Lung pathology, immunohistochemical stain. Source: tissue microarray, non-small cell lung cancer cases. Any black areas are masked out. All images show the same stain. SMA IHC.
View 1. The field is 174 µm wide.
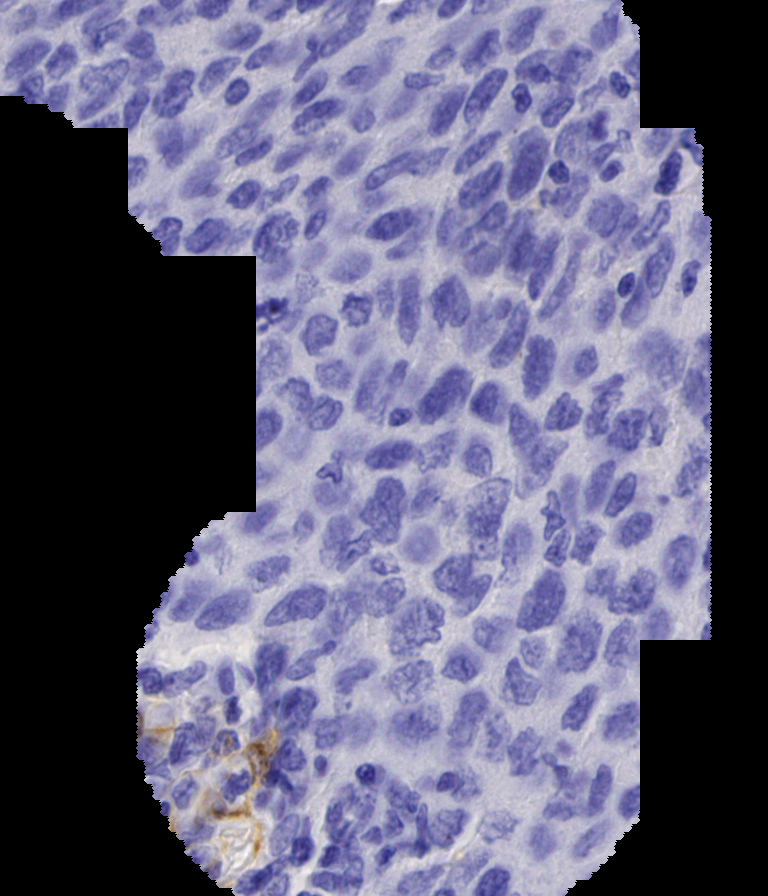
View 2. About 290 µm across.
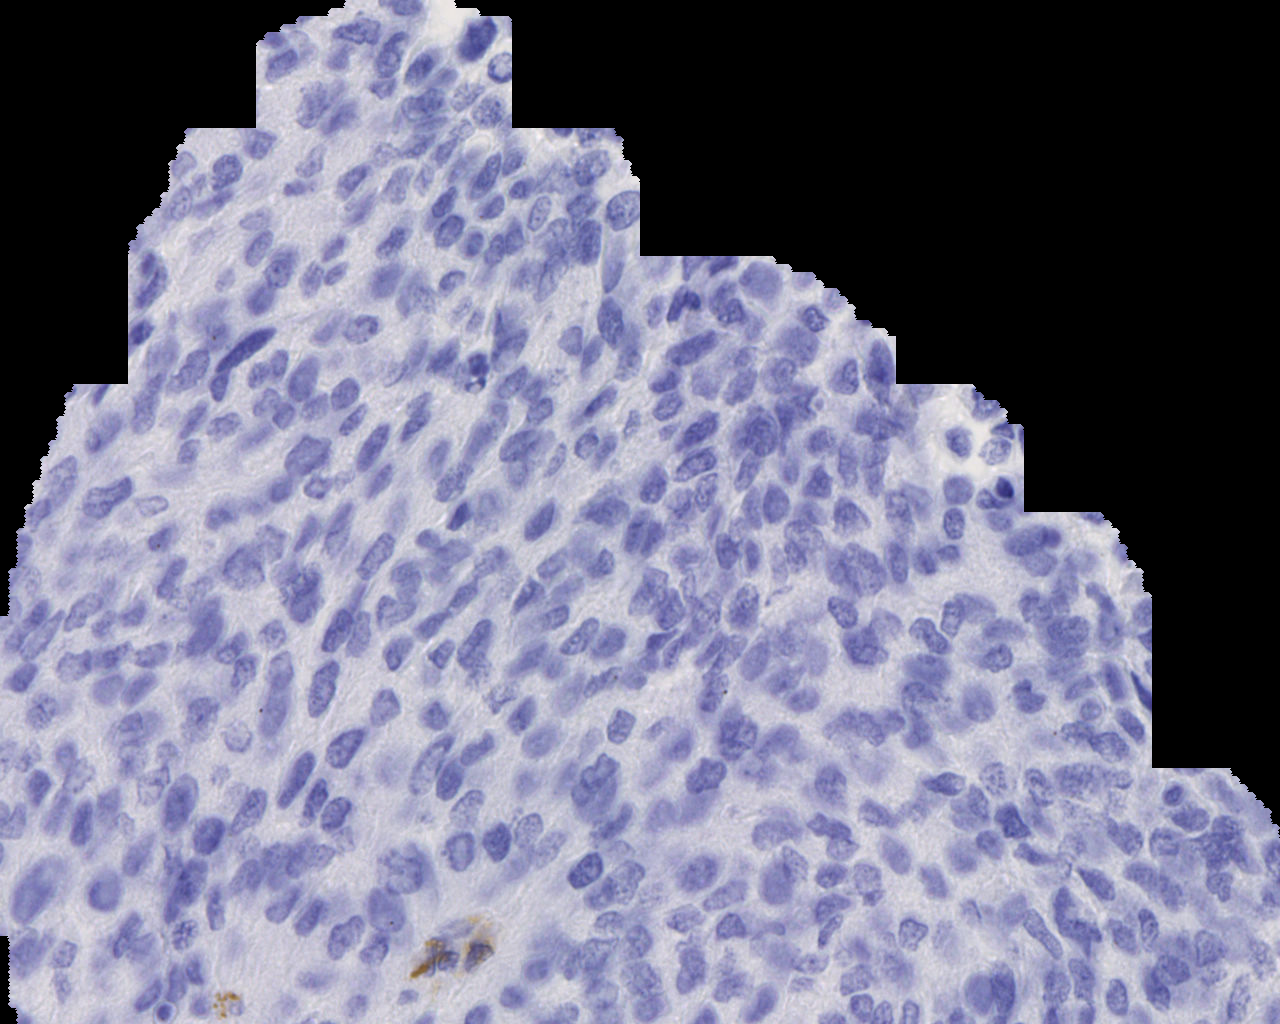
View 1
The region was marked as tumor cells.
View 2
This field shows tumor cells.